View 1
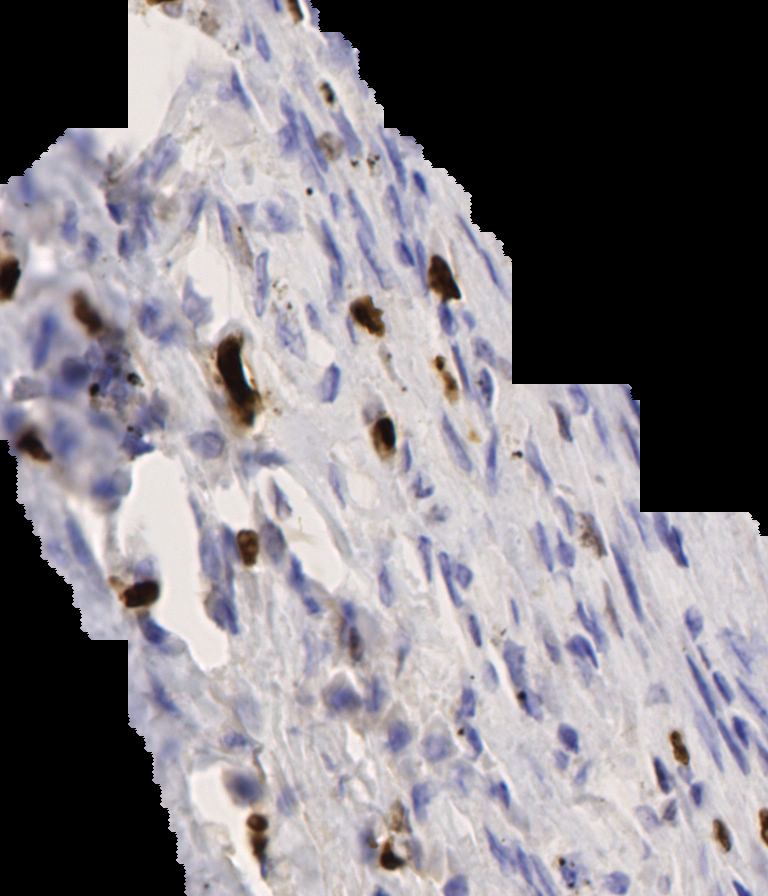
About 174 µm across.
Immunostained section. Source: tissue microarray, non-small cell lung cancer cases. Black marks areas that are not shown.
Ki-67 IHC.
Stromal tissue.
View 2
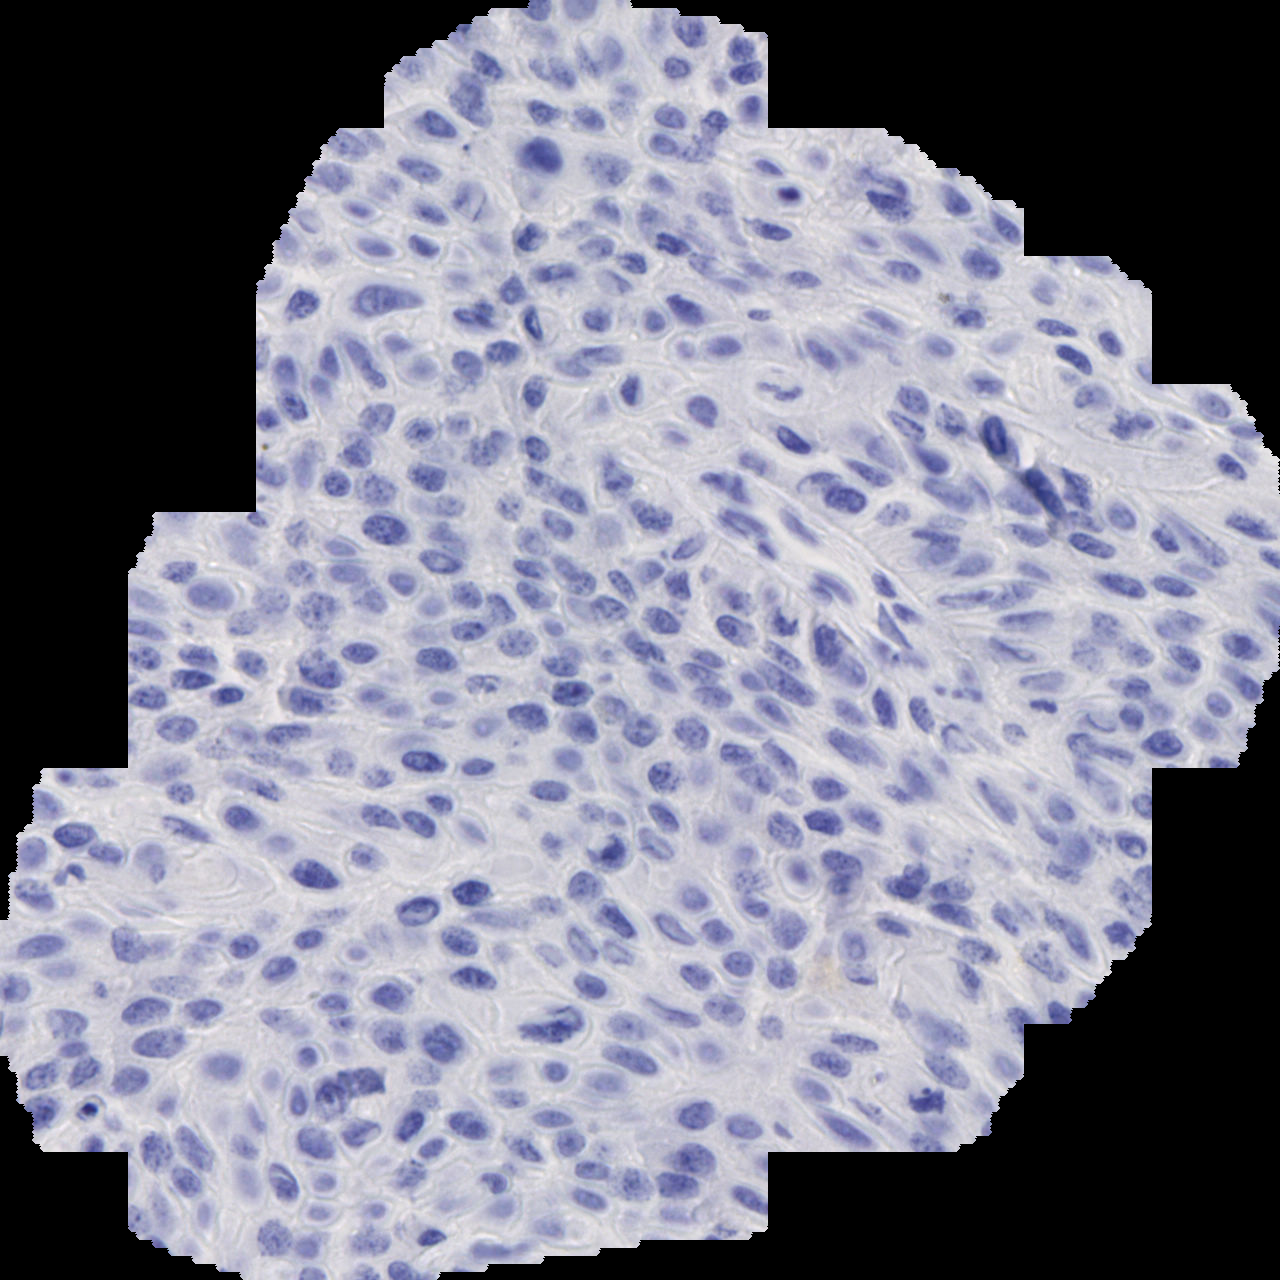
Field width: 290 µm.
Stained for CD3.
Tissue type: tumor.